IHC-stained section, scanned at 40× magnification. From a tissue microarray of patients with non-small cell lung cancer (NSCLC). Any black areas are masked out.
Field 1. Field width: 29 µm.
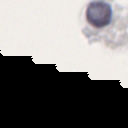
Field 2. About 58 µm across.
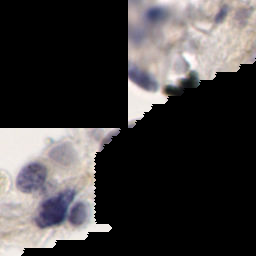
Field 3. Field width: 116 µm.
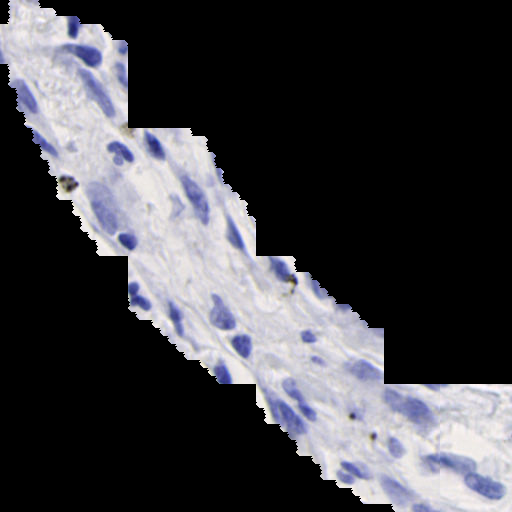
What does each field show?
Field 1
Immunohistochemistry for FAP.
Alveolar tissue.
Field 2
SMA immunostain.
Alveolar tissue.
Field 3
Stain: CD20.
Stroma.